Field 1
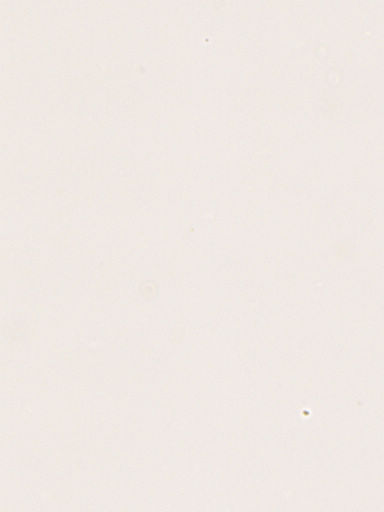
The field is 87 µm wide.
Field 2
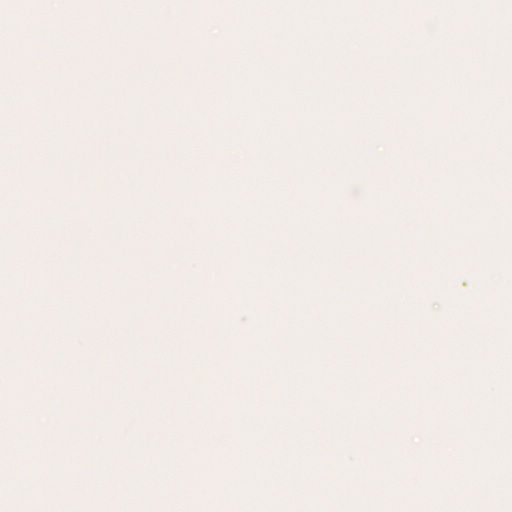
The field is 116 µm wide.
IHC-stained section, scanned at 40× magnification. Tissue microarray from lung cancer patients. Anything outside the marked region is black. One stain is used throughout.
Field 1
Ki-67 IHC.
Background.
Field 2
Tissue type: background.